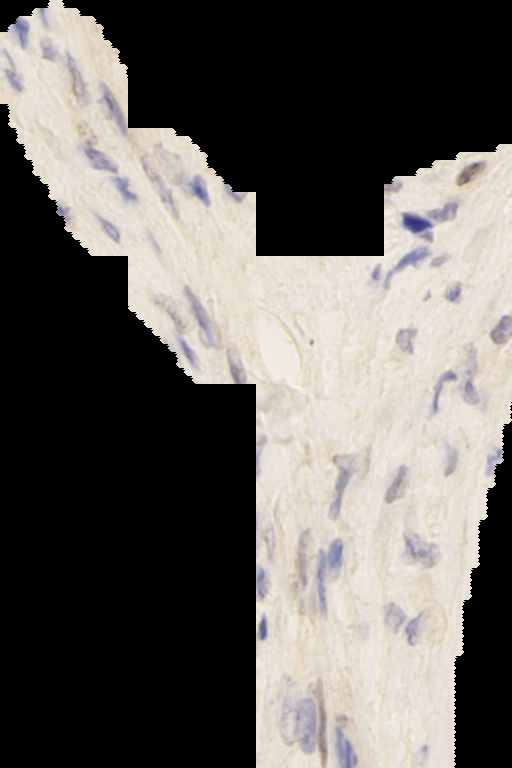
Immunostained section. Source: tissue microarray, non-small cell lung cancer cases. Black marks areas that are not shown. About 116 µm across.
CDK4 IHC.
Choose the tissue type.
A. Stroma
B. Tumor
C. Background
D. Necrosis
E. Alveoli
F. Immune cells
A. Stroma